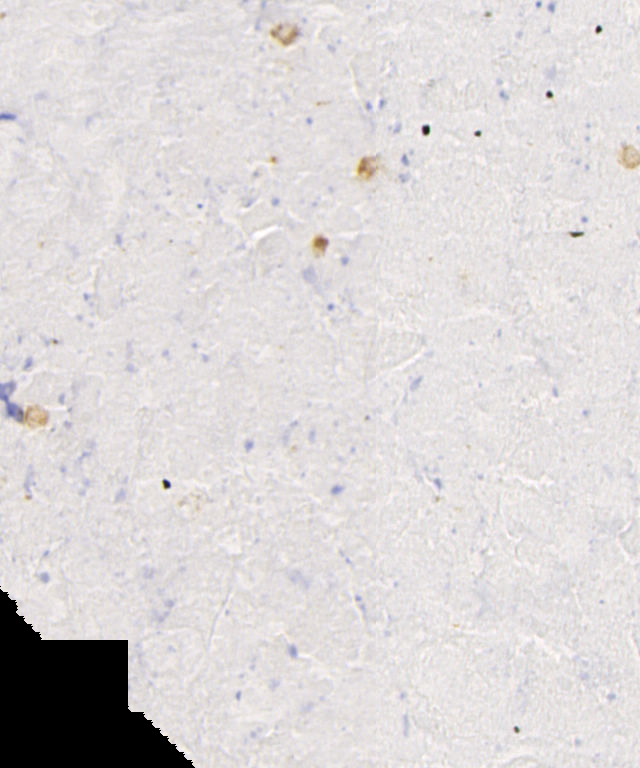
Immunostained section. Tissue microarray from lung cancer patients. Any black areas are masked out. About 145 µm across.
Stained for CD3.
The region was marked as necrotic tissue.